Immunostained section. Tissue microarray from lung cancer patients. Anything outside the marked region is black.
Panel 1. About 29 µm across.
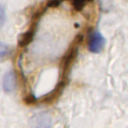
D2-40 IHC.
The region was marked as alveolar tissue.
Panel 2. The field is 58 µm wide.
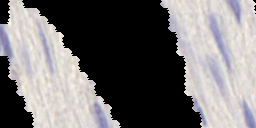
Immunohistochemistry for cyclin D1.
This field shows stromal tissue.
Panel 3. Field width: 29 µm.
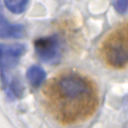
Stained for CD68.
Predominantly alveolar tissue.